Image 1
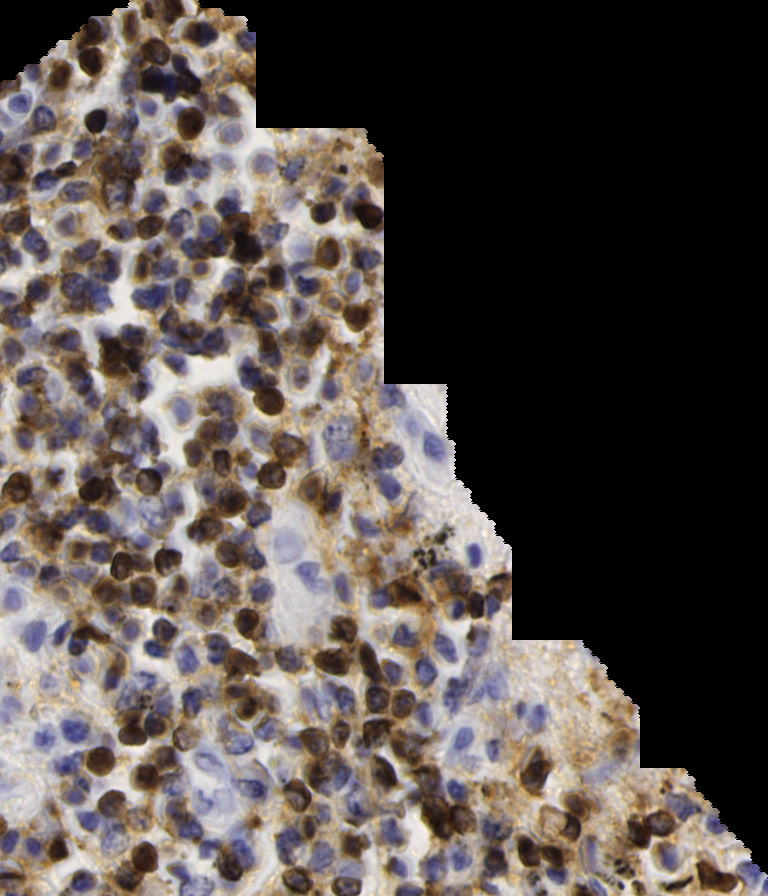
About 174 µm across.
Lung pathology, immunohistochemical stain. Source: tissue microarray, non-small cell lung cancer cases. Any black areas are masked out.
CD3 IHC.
Tissue type: immune cells.
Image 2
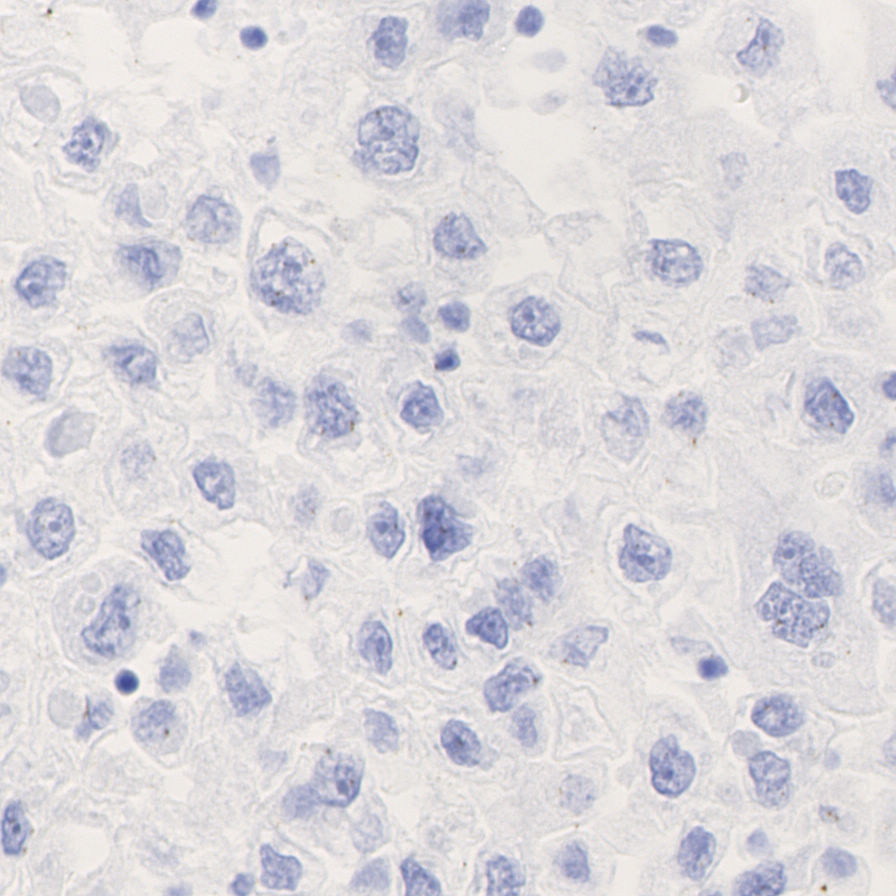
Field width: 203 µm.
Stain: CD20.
This field shows tumor tissue.
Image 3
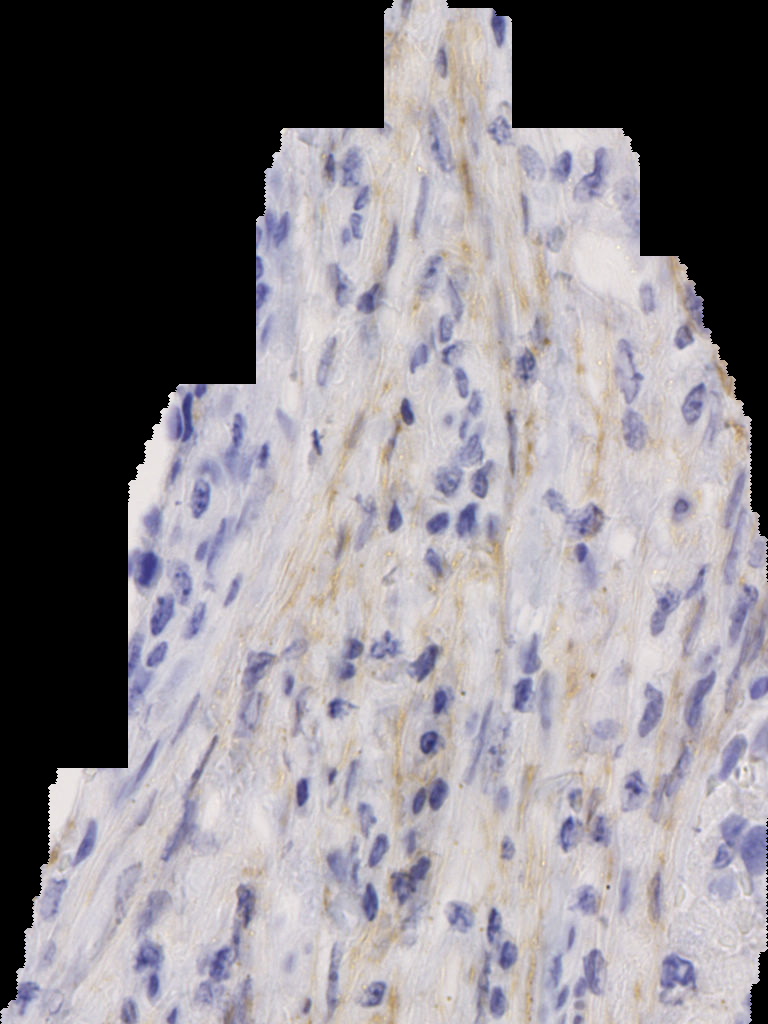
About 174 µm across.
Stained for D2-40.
Tissue type: stroma.
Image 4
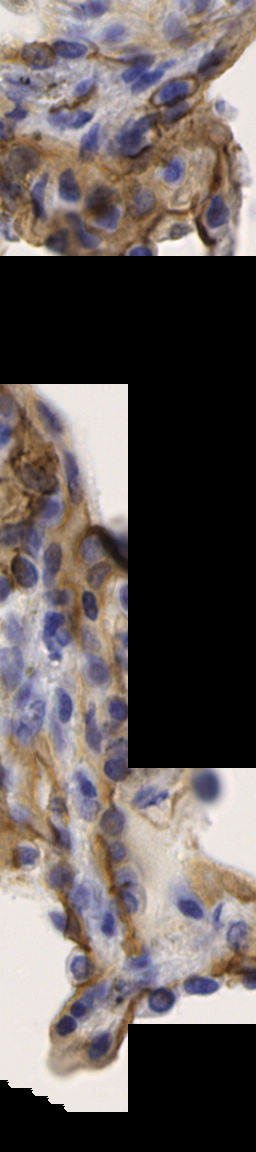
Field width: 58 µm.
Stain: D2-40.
Predominantly alveoli.